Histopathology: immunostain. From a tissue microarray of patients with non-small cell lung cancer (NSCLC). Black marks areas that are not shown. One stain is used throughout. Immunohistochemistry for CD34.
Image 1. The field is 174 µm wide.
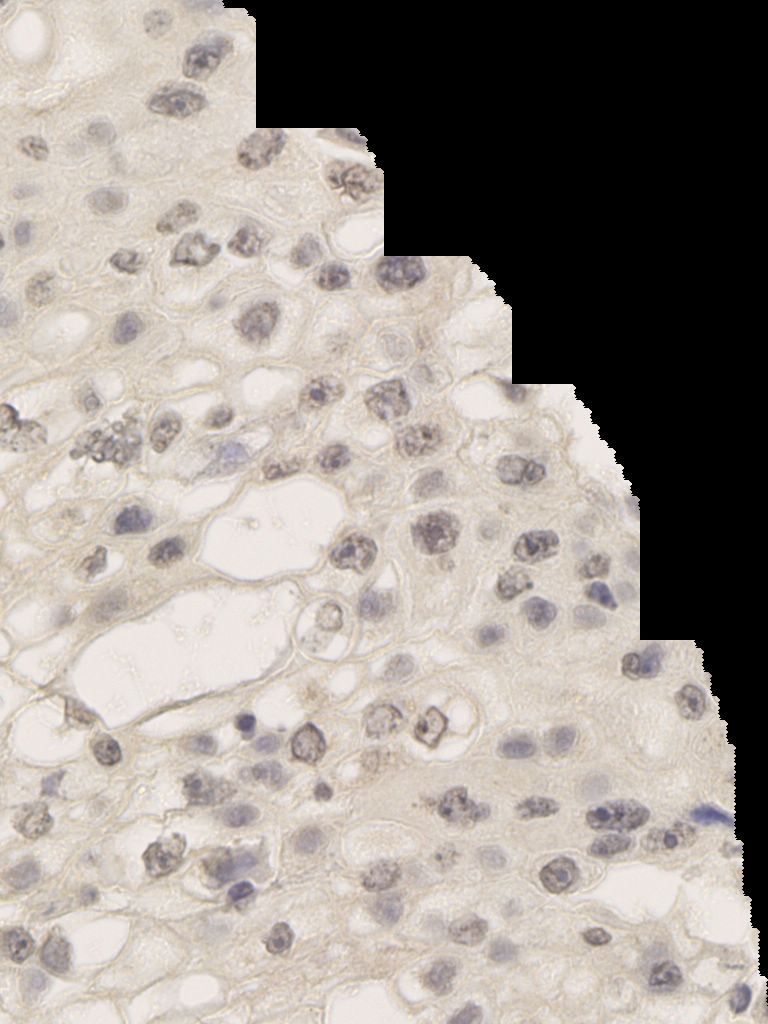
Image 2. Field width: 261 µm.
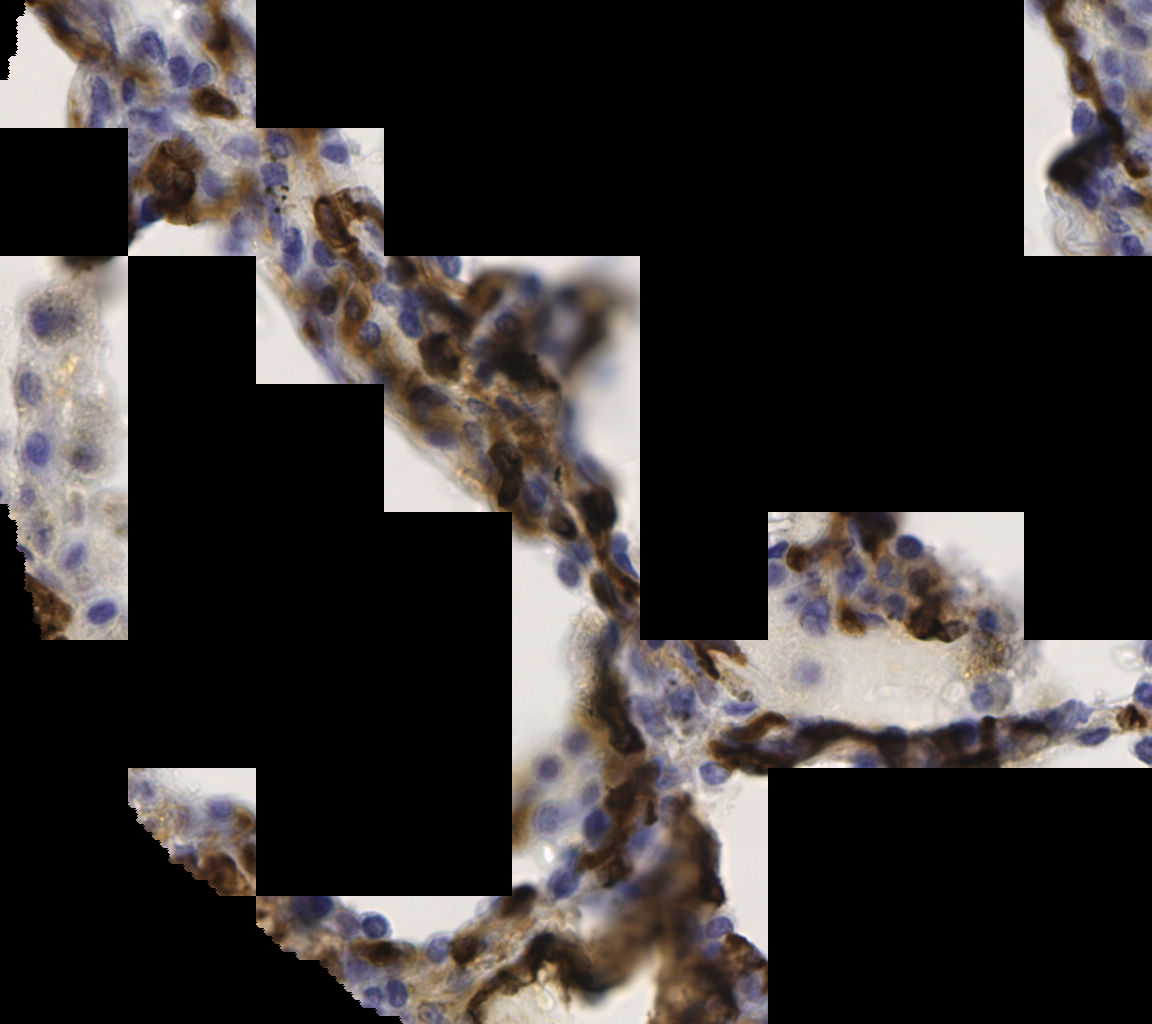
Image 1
Tissue type: tumor.
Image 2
Alveoli.